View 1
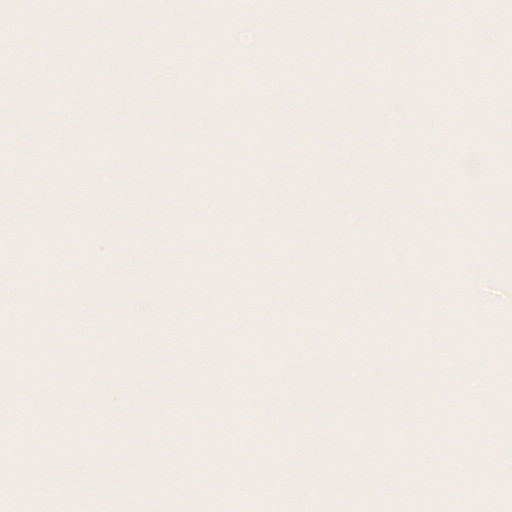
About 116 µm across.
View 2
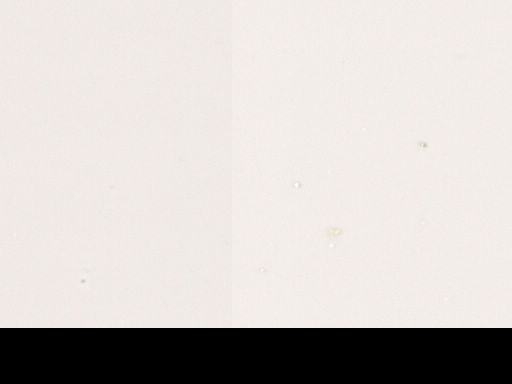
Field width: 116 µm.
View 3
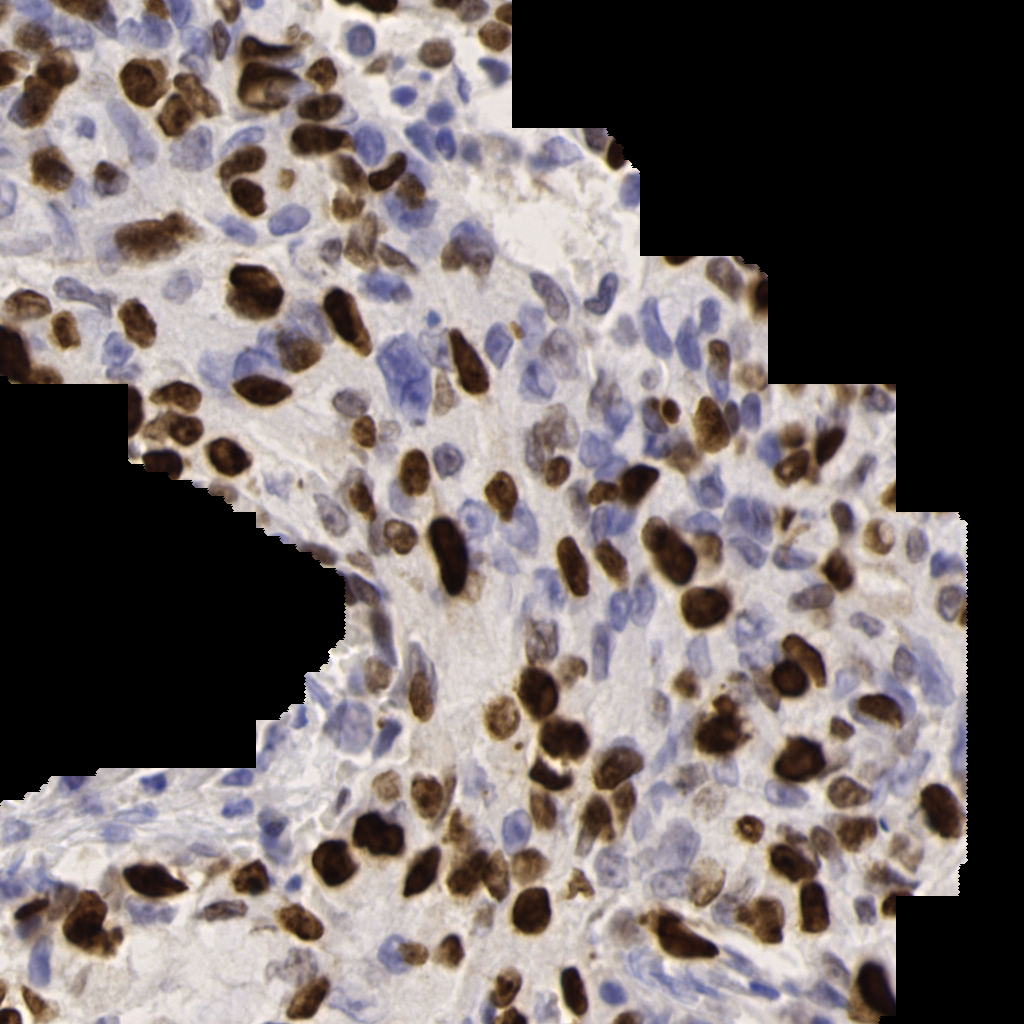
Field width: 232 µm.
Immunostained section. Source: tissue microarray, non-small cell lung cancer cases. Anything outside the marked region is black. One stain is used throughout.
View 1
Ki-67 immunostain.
Labeled "background".
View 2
Tissue type: background.
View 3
This field shows tumor cells.